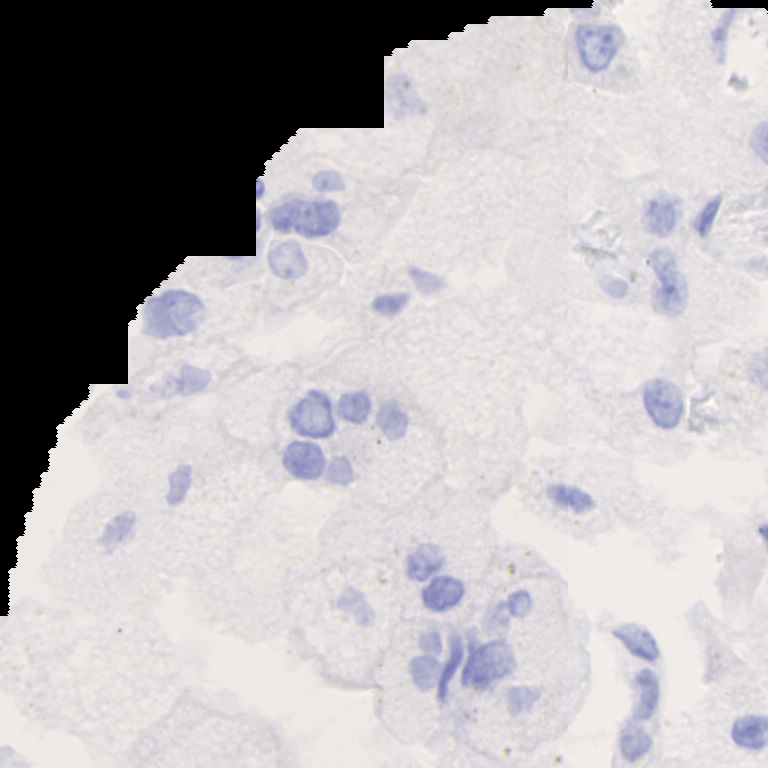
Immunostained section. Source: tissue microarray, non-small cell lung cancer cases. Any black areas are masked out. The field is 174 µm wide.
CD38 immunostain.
The field consists mainly of tumor cells.